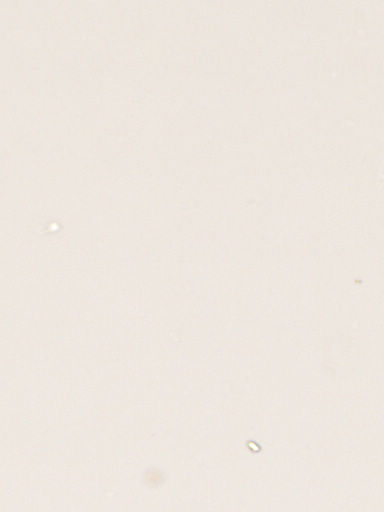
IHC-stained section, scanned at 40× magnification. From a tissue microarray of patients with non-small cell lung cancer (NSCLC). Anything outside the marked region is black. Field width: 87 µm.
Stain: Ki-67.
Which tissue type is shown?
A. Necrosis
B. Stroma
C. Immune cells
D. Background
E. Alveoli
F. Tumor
D. Background